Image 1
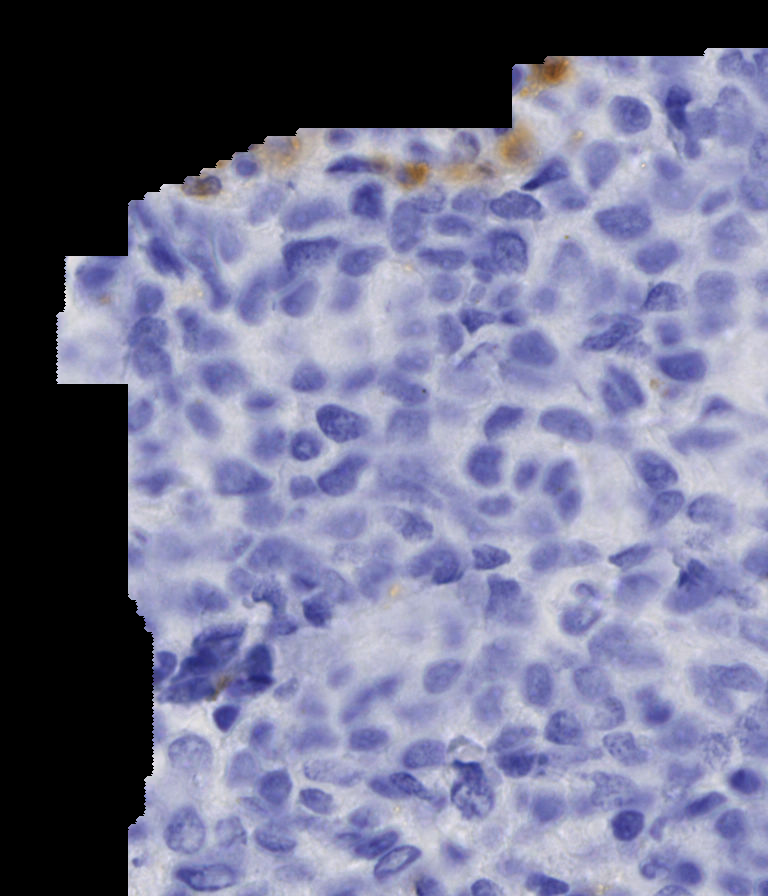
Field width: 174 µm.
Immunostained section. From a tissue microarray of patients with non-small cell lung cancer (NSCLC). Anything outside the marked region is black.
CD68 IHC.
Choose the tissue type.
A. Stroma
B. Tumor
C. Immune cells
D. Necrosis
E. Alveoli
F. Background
B. Tumor
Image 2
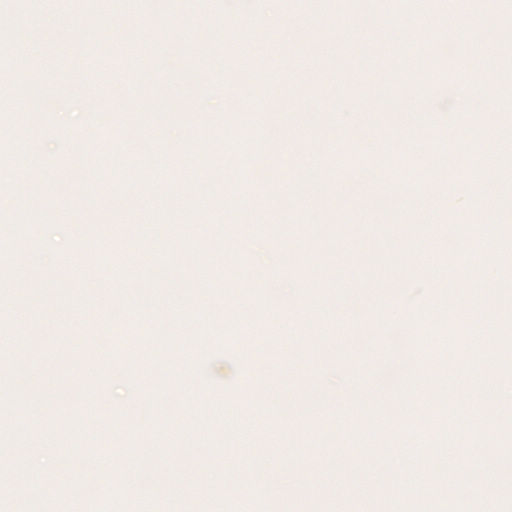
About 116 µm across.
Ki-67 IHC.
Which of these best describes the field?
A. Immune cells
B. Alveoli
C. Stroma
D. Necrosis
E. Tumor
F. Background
F. Background